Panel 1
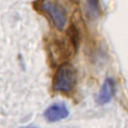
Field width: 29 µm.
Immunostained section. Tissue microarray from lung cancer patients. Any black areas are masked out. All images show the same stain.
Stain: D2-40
Tissue: alveoli
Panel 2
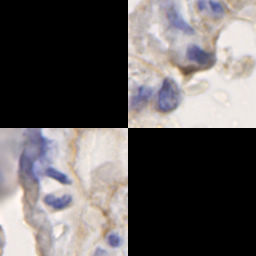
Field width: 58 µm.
Tissue: alveoli
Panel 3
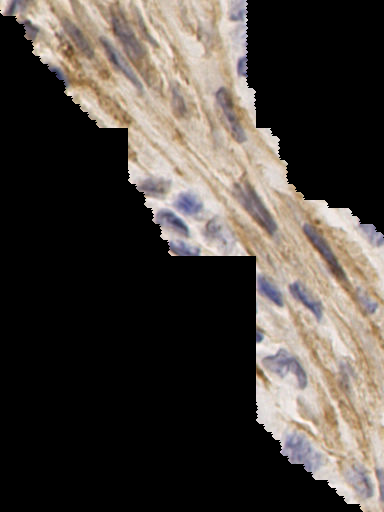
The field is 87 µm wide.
Tissue: stroma
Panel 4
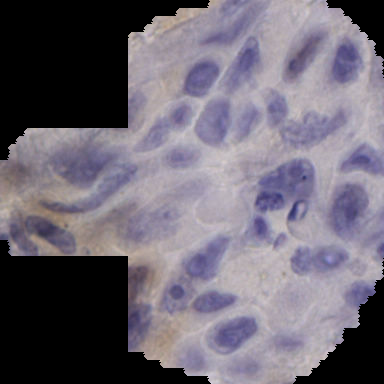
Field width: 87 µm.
Tissue: tumor